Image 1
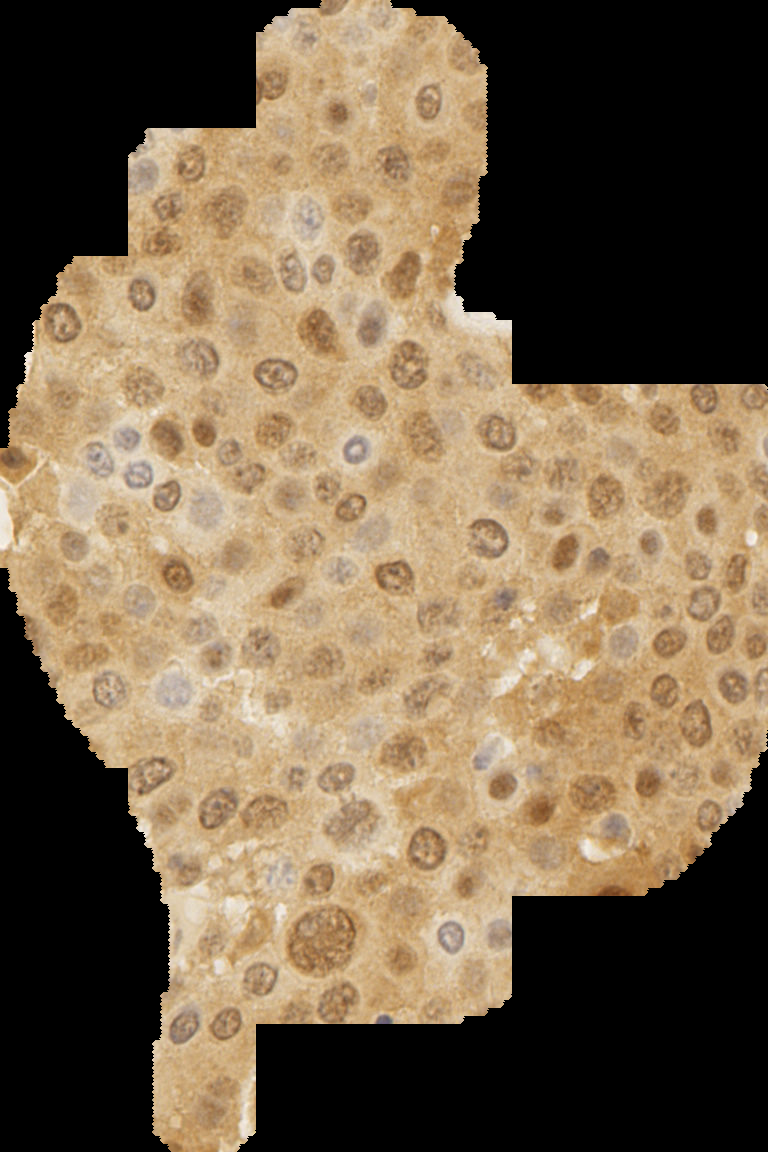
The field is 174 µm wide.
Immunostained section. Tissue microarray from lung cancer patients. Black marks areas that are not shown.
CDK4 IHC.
The region was marked as tumor.
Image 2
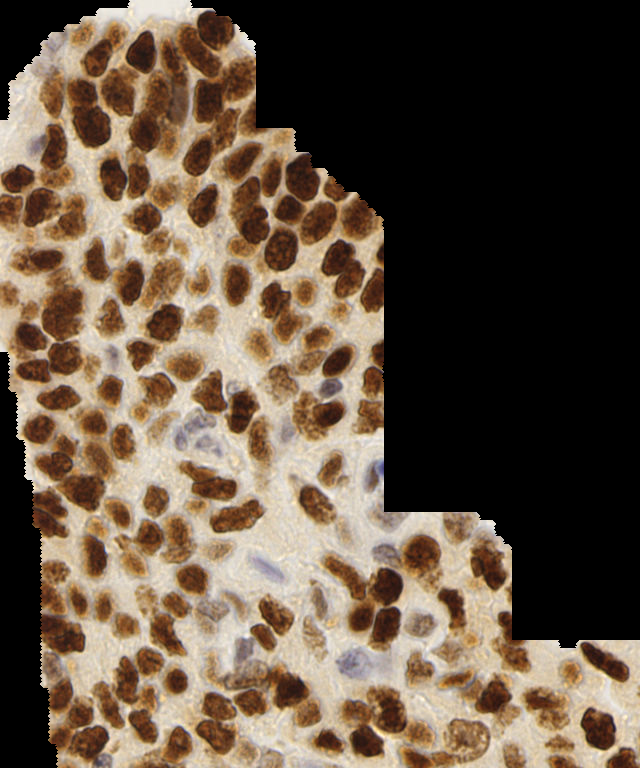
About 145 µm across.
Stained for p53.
Tumor.
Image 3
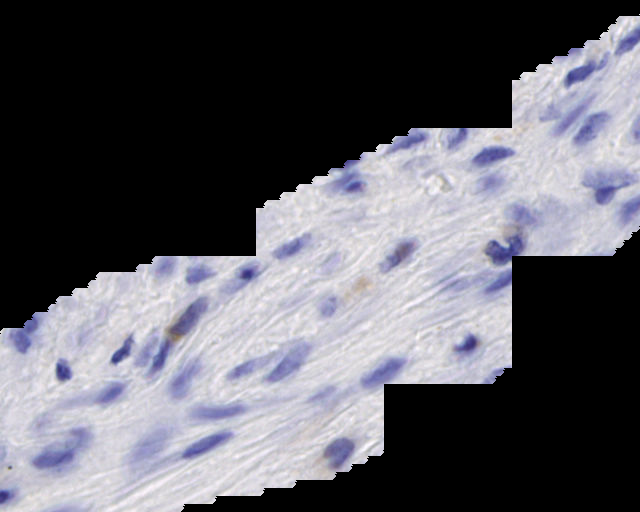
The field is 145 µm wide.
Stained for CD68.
The field consists mainly of stromal tissue.